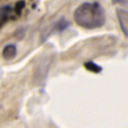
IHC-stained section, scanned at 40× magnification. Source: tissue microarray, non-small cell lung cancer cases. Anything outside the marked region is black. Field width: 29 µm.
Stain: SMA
Tissue: alveoli